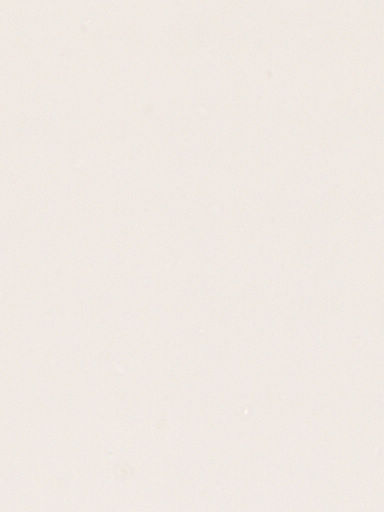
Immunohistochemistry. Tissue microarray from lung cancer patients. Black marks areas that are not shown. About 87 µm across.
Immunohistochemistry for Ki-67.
{"tissue": "background"}